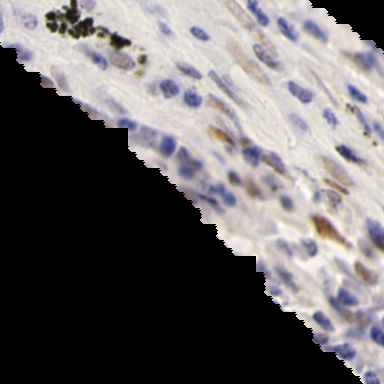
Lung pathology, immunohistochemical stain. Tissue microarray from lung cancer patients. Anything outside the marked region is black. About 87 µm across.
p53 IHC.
The field consists mainly of stromal tissue.